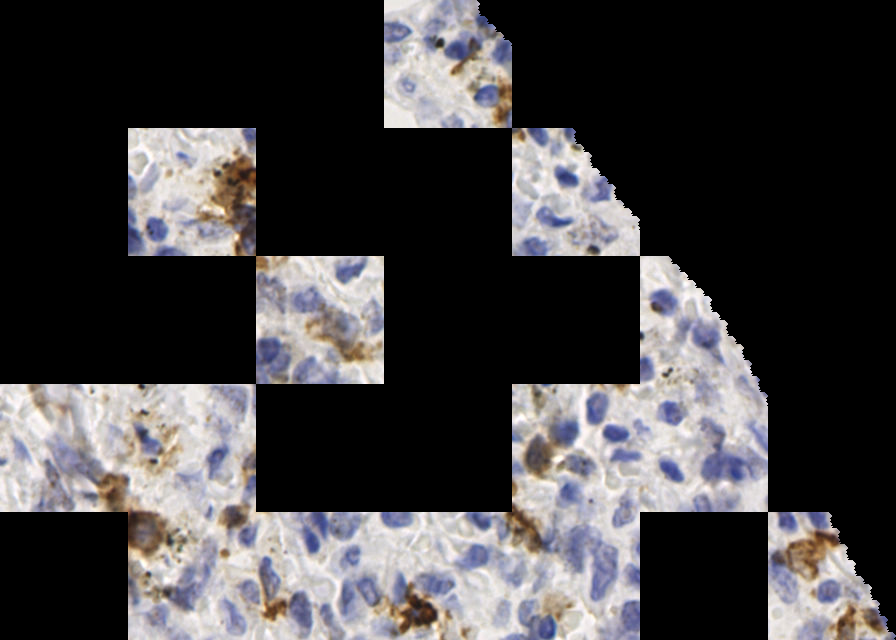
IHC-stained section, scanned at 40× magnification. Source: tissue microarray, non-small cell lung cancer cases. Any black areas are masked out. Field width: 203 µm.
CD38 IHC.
Alveoli.